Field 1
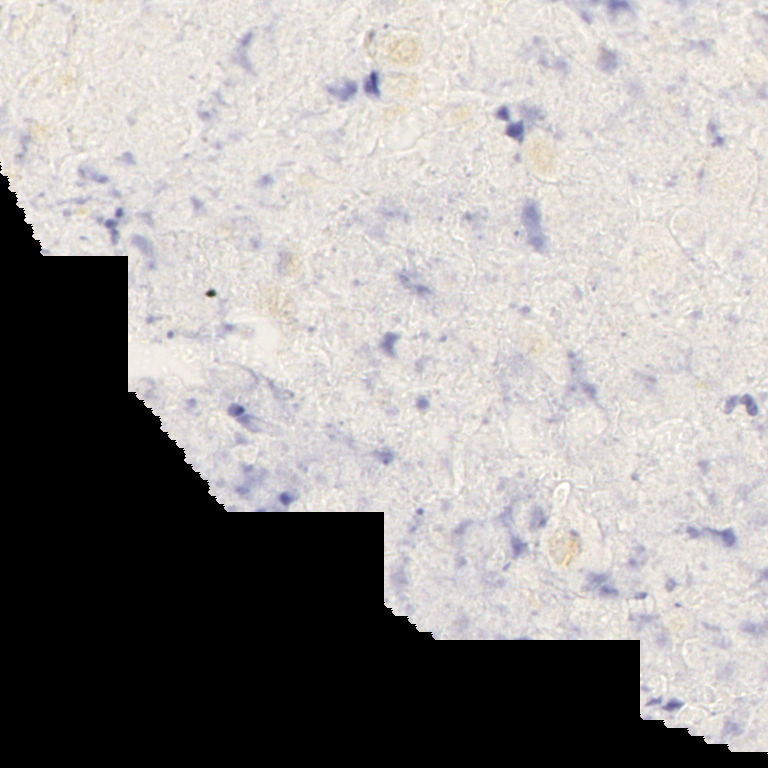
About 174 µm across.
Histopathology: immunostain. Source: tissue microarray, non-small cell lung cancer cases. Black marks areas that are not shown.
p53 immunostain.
Tissue type: necrosis.
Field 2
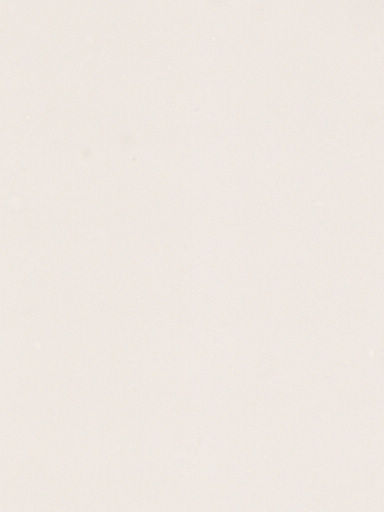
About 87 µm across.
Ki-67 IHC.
Tissue type: background.
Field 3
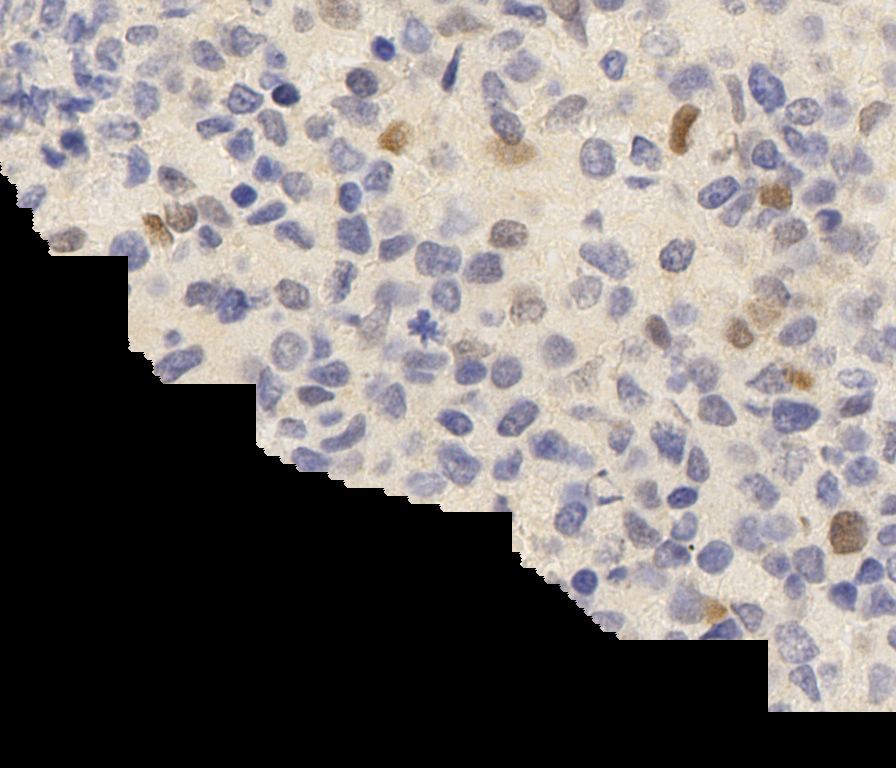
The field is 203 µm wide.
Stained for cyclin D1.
Tumor tissue.
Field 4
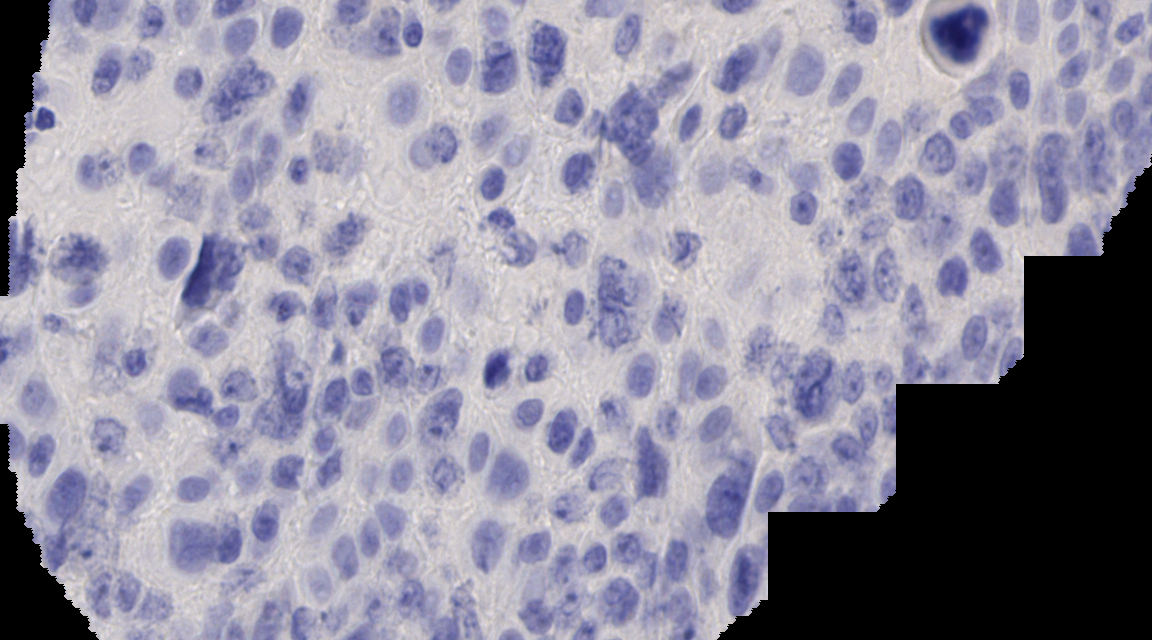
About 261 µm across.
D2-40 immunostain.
Tumor tissue.